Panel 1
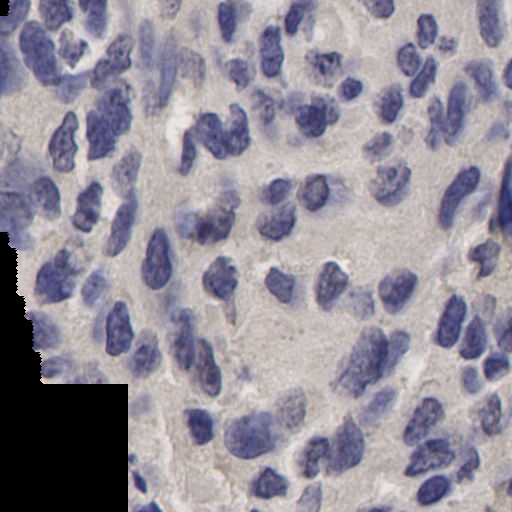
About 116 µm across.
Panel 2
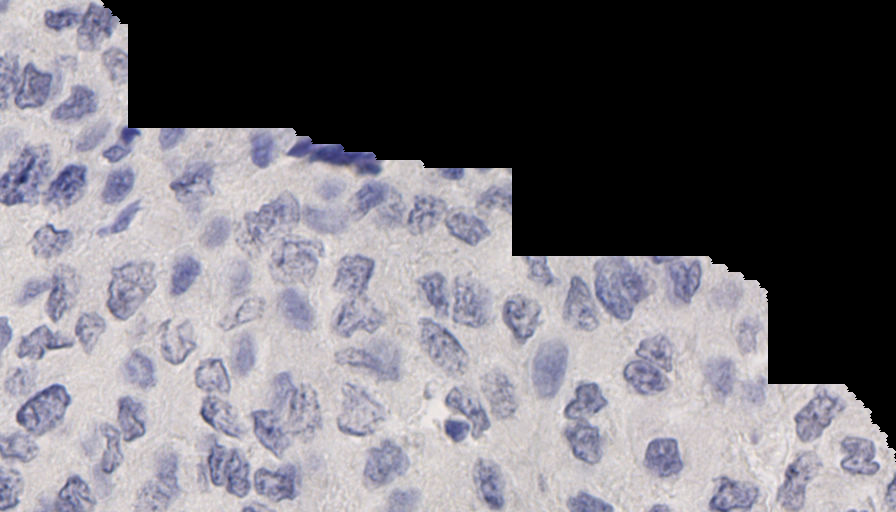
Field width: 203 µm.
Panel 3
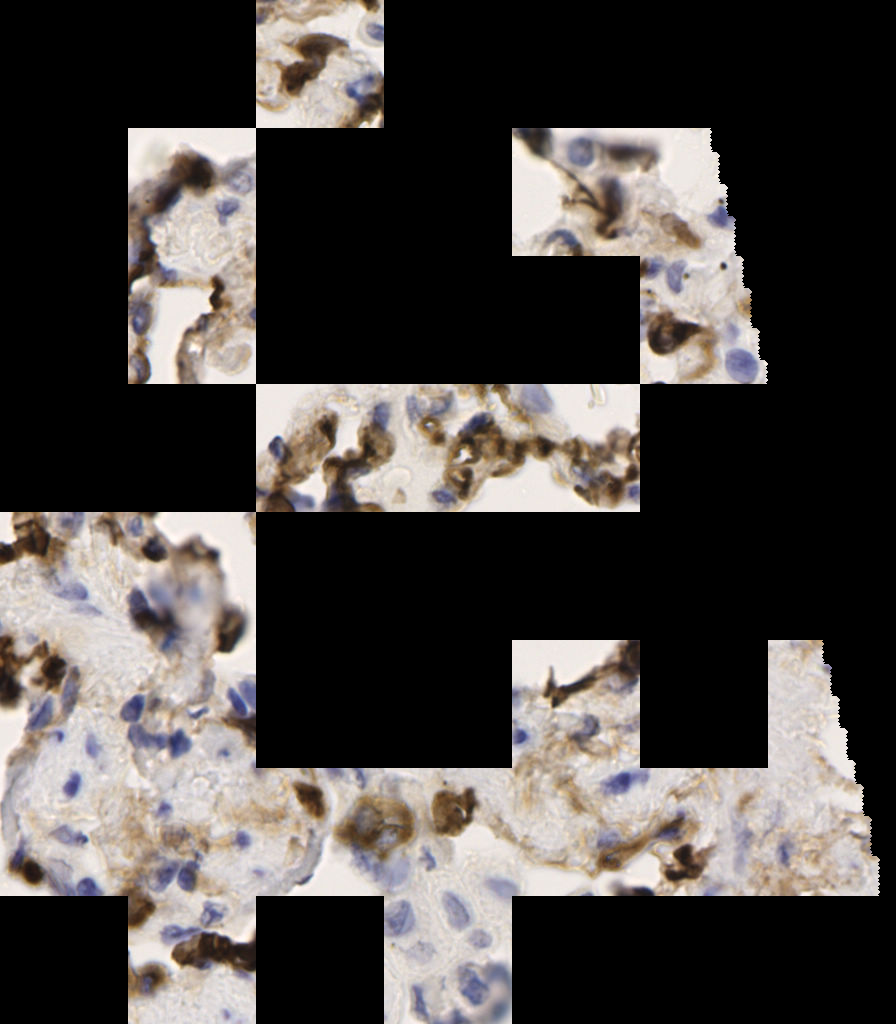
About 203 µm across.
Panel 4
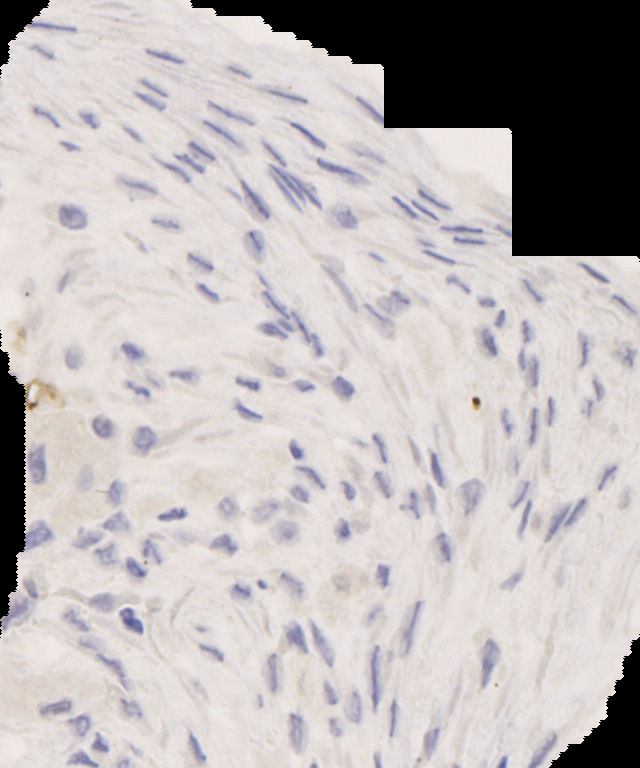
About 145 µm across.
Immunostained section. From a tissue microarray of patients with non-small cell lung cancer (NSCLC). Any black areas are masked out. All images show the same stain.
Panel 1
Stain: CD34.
This field shows tumor.
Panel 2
Predominantly tumor.
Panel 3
Tissue type: alveoli.
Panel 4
Tissue type: stroma.